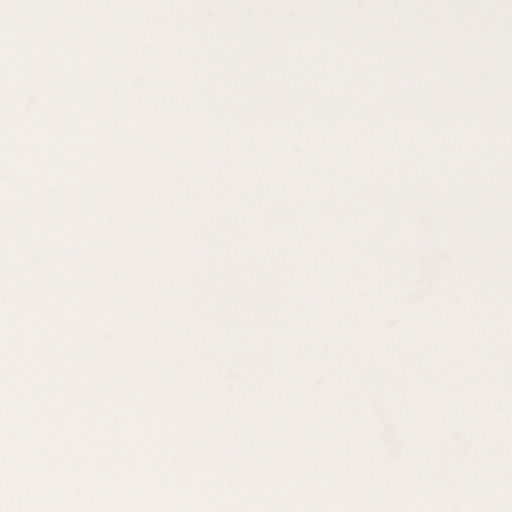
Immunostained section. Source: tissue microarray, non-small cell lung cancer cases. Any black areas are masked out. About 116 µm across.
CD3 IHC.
Tissue type: background.